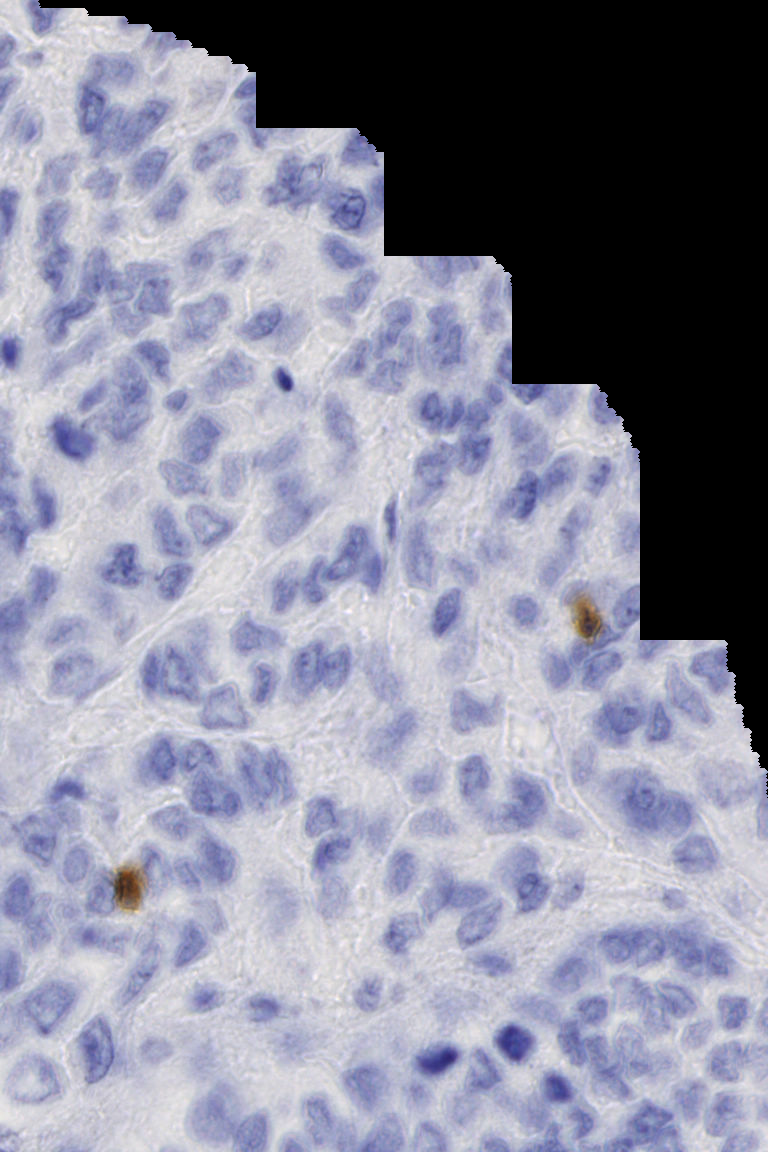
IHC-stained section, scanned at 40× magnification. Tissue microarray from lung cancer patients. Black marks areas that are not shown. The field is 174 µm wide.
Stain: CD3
Tissue: tumor